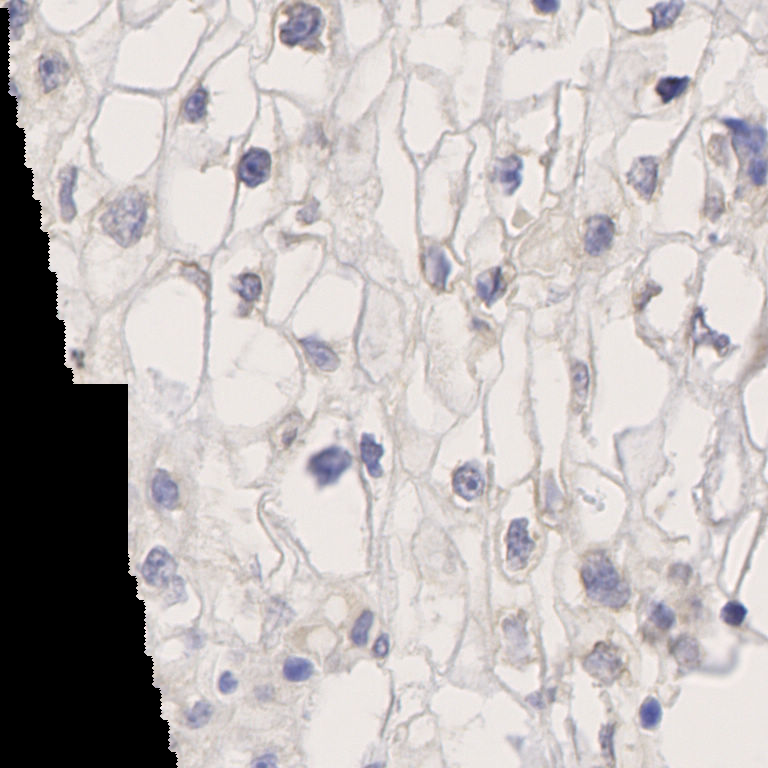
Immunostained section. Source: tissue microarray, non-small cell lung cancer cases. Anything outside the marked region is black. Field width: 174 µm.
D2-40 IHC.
This field shows tumor tissue.